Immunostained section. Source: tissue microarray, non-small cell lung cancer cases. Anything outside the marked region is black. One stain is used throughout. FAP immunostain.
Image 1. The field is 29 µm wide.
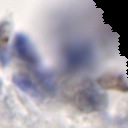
Predominantly alveolar tissue.
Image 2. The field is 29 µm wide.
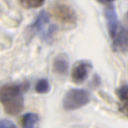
This field shows alveolar tissue.